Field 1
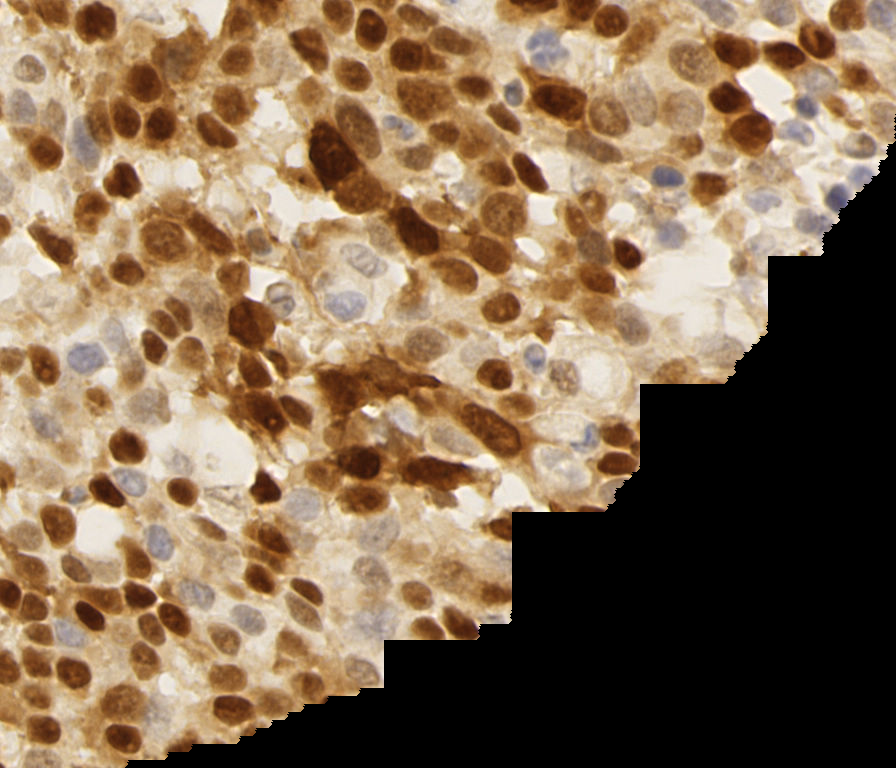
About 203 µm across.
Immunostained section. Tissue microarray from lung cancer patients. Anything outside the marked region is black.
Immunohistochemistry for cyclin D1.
Predominantly tumor tissue.
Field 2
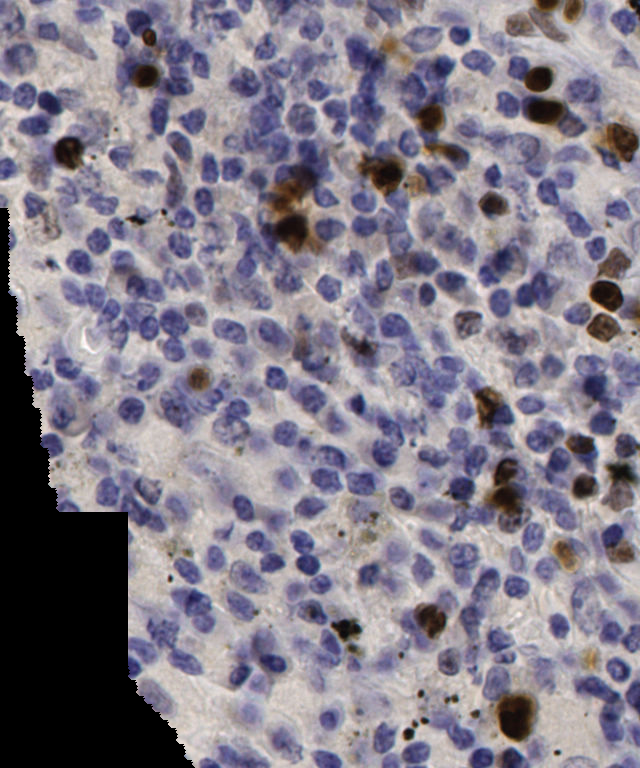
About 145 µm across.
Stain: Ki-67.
Immune cells.
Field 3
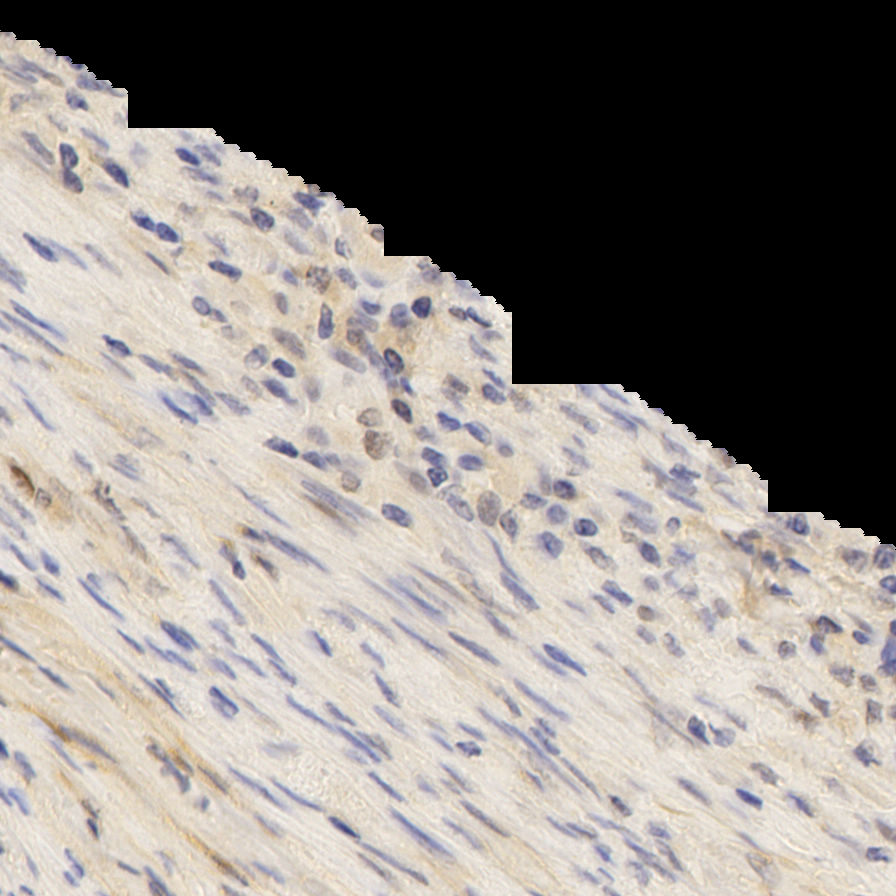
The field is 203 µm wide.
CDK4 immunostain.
Stromal tissue.